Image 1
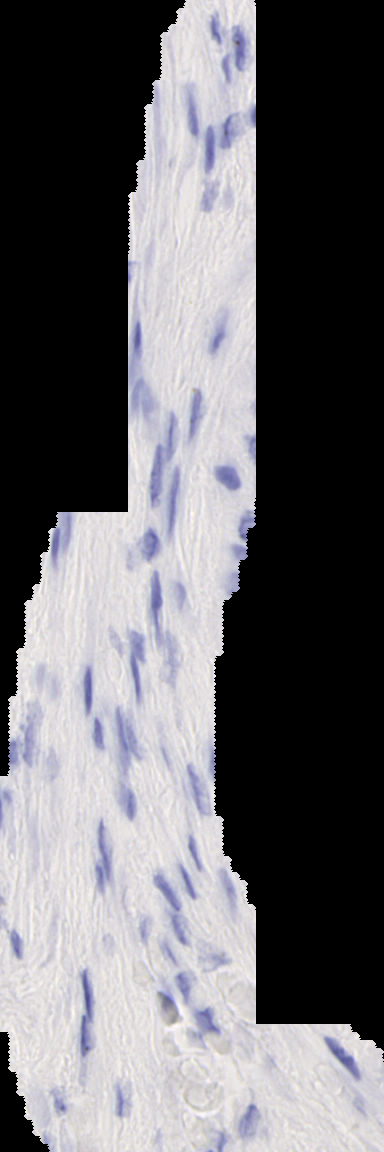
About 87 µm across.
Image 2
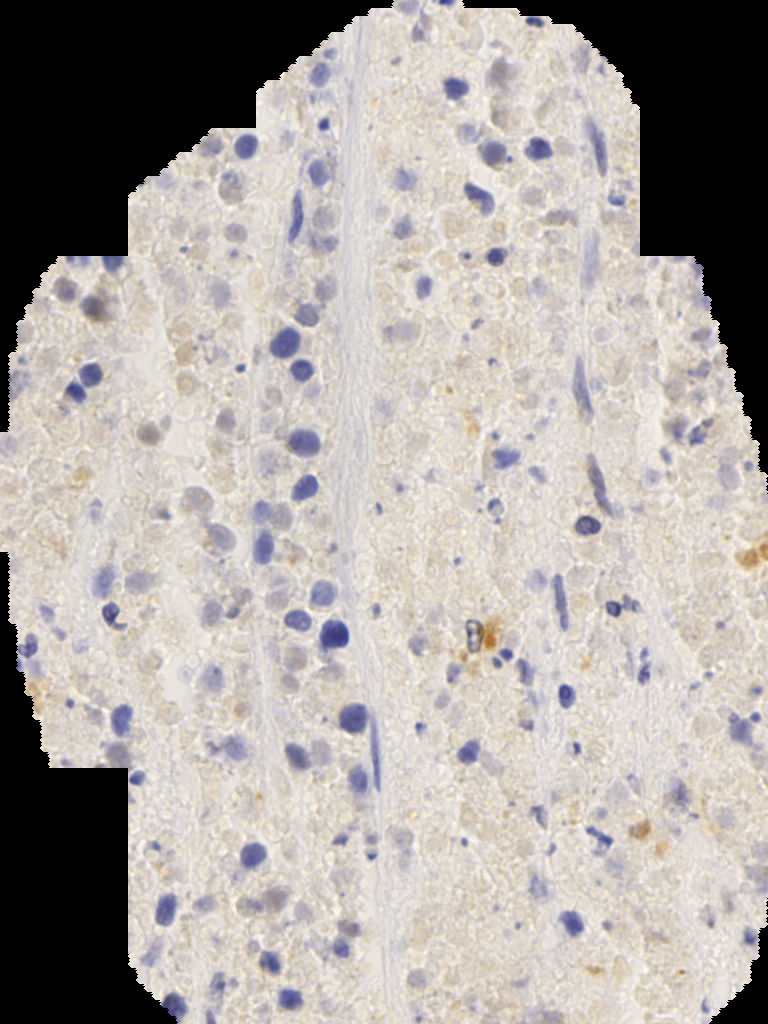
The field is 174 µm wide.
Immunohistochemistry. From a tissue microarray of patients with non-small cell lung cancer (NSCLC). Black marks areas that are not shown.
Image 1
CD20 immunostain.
This field shows stromal tissue.
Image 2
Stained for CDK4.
This field shows necrosis.